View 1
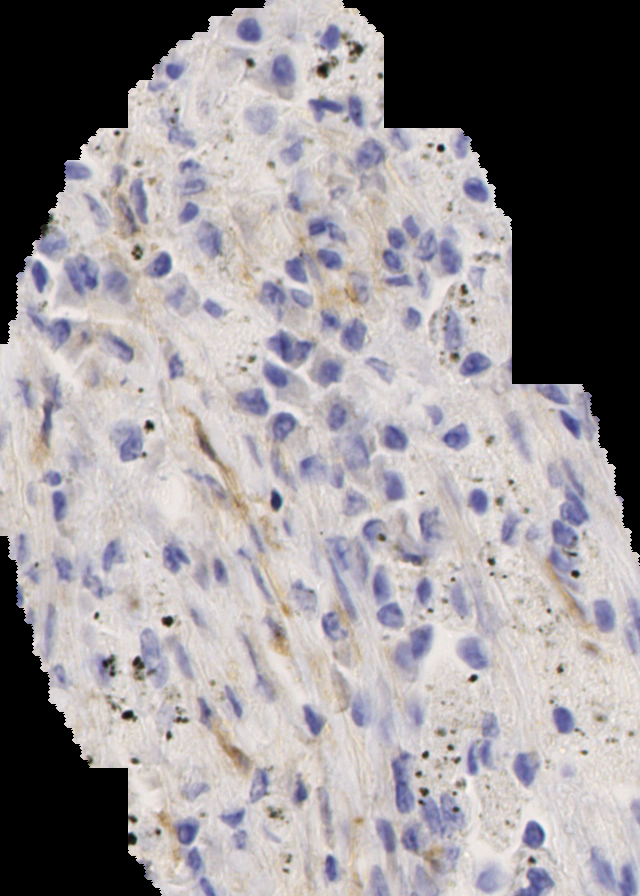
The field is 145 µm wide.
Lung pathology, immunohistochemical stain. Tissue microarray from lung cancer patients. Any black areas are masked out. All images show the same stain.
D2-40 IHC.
The field consists mainly of stromal tissue.
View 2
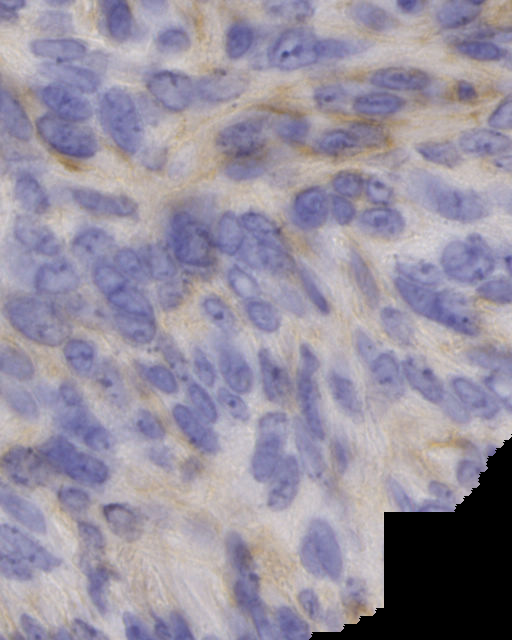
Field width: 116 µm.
Tumor.
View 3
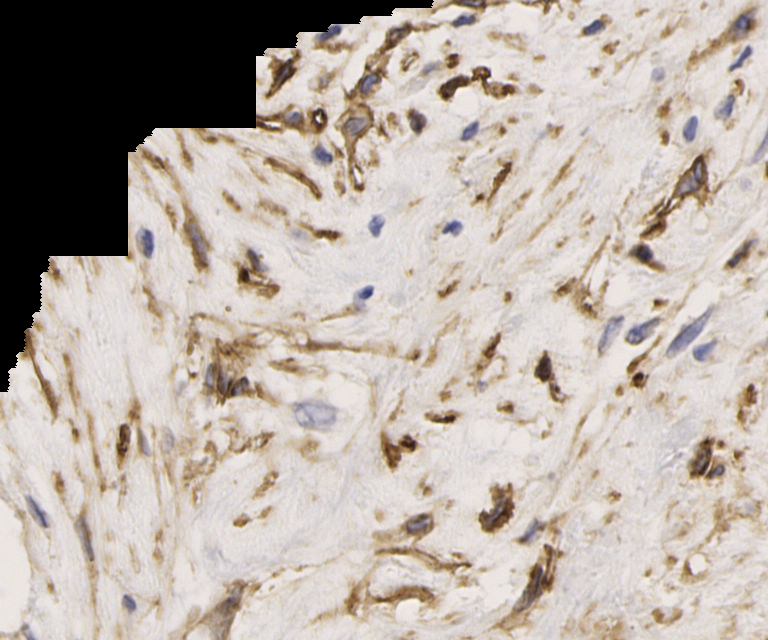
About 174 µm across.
Predominantly stromal tissue.